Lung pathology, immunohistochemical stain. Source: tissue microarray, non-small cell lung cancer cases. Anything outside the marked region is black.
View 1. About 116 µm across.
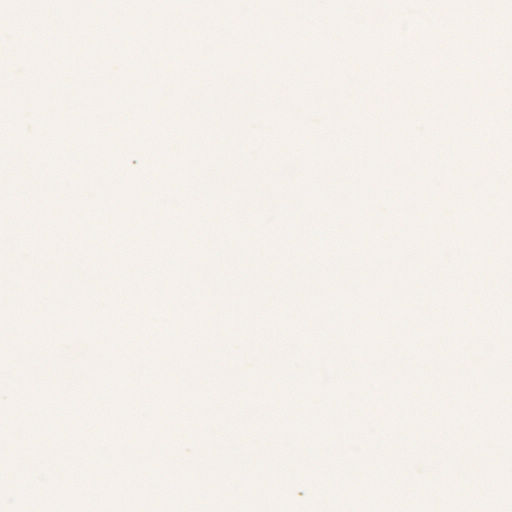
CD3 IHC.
Labeled "background".
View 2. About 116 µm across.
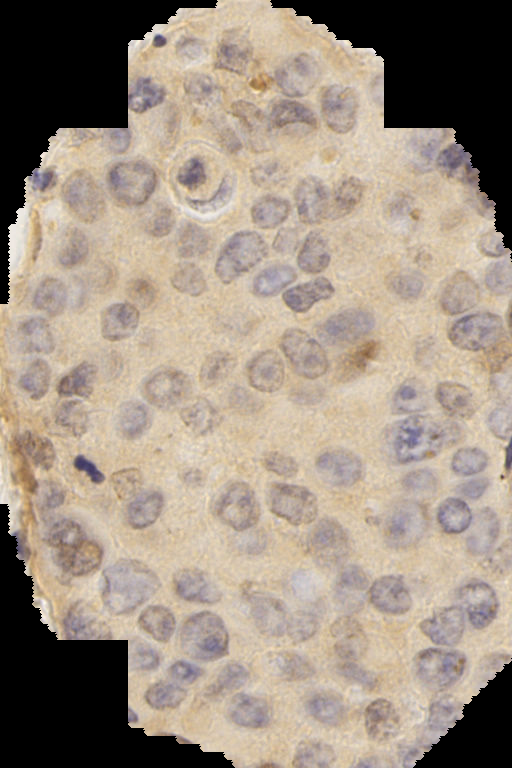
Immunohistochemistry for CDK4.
Predominantly tumor cells.